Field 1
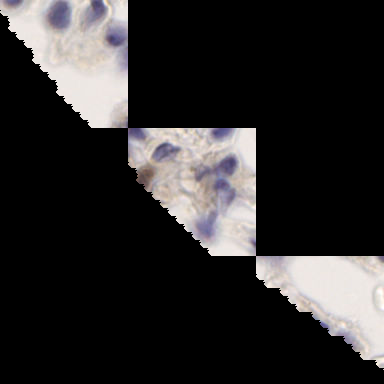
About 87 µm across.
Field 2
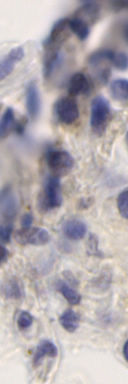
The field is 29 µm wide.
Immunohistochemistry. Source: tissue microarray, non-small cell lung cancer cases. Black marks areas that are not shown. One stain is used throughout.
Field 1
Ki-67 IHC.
Tissue type: alveoli.
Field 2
The region was marked as alveoli.